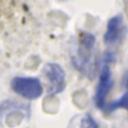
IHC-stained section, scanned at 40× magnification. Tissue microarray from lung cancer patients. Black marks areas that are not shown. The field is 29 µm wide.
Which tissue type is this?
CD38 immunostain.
Alveoli.